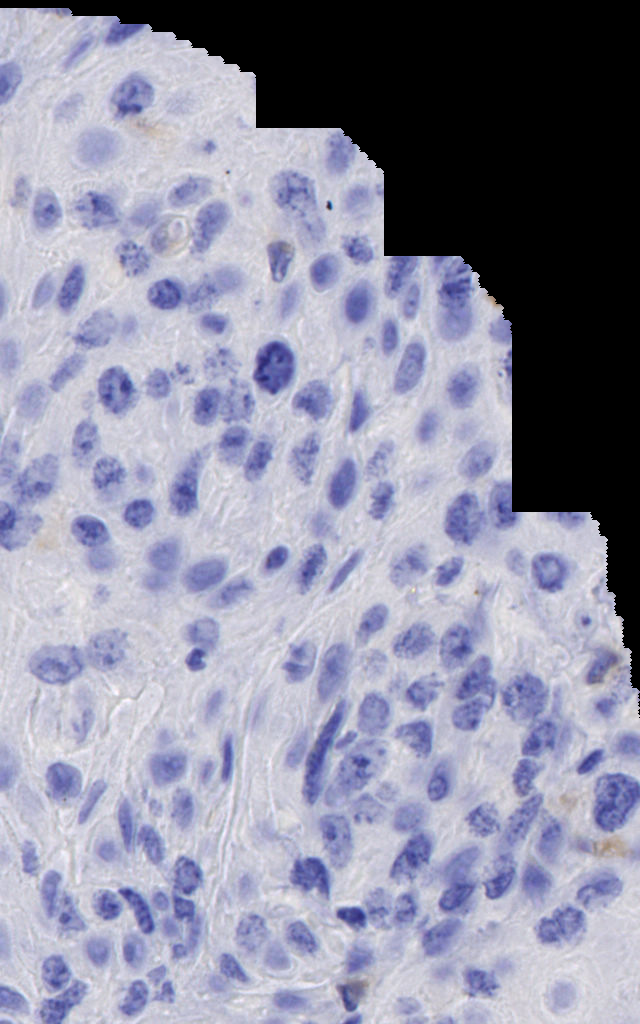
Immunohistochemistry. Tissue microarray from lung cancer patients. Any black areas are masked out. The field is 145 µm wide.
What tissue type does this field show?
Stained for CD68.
Tumor.